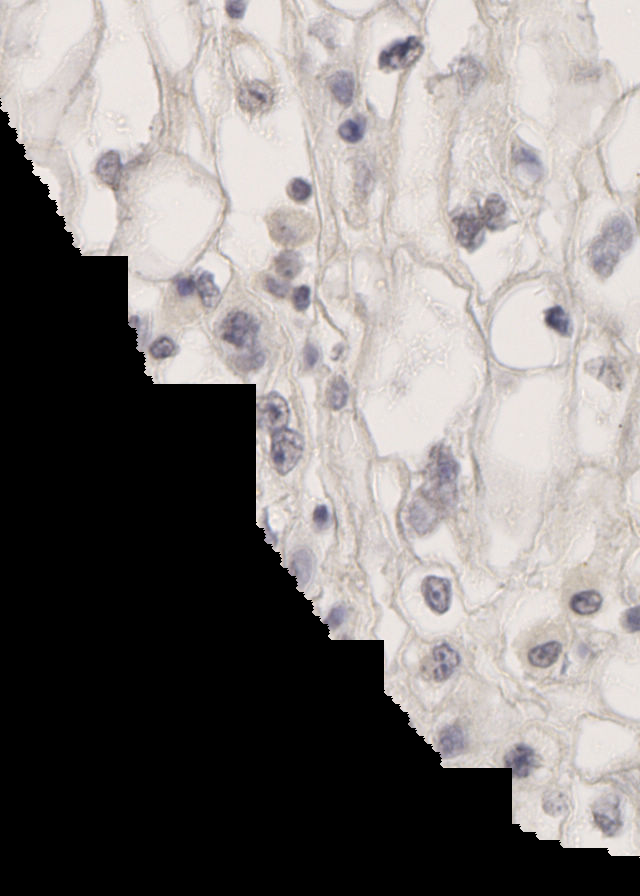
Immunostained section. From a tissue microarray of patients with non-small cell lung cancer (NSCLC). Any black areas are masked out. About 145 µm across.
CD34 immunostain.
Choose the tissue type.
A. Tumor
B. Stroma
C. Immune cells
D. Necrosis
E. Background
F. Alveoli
A. Tumor